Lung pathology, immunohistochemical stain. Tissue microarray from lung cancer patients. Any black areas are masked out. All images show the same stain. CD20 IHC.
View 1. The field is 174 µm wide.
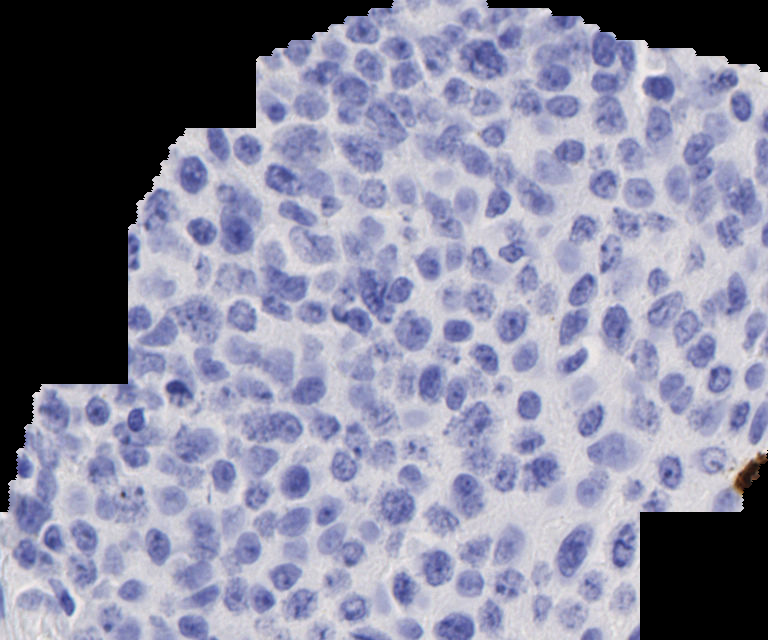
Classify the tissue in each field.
Tumor cells.
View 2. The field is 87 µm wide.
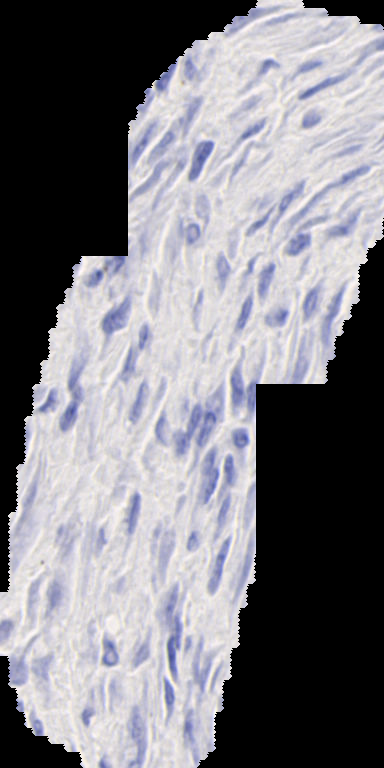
Stroma.
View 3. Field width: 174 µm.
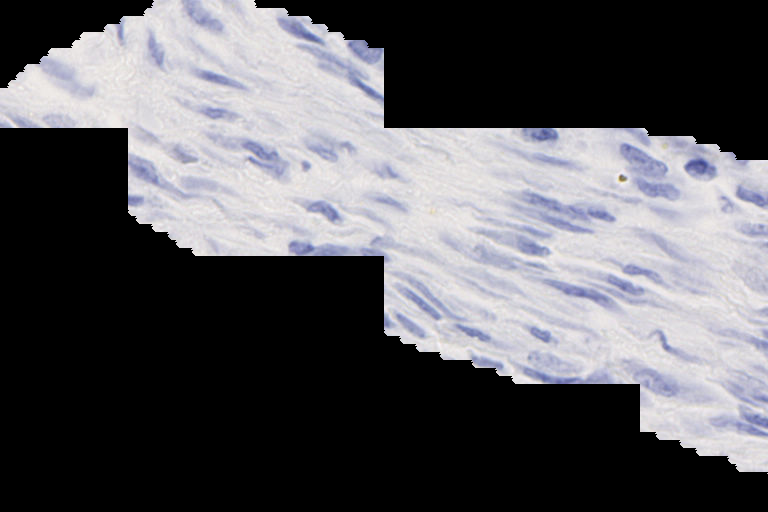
Stroma.